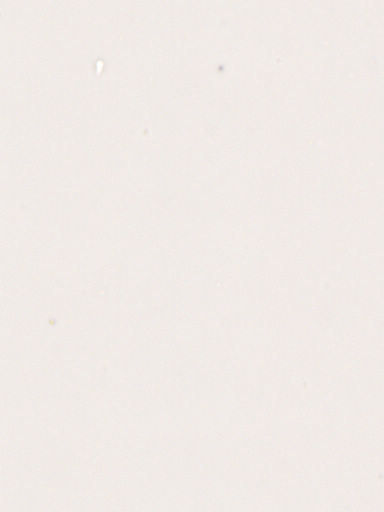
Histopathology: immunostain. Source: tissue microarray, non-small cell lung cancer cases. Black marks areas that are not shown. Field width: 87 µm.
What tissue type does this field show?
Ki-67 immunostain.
Background.